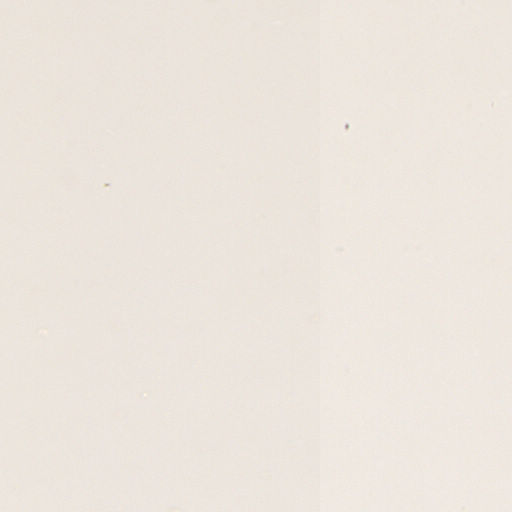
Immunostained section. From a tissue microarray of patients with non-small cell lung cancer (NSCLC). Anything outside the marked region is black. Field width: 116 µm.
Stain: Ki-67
Tissue: background